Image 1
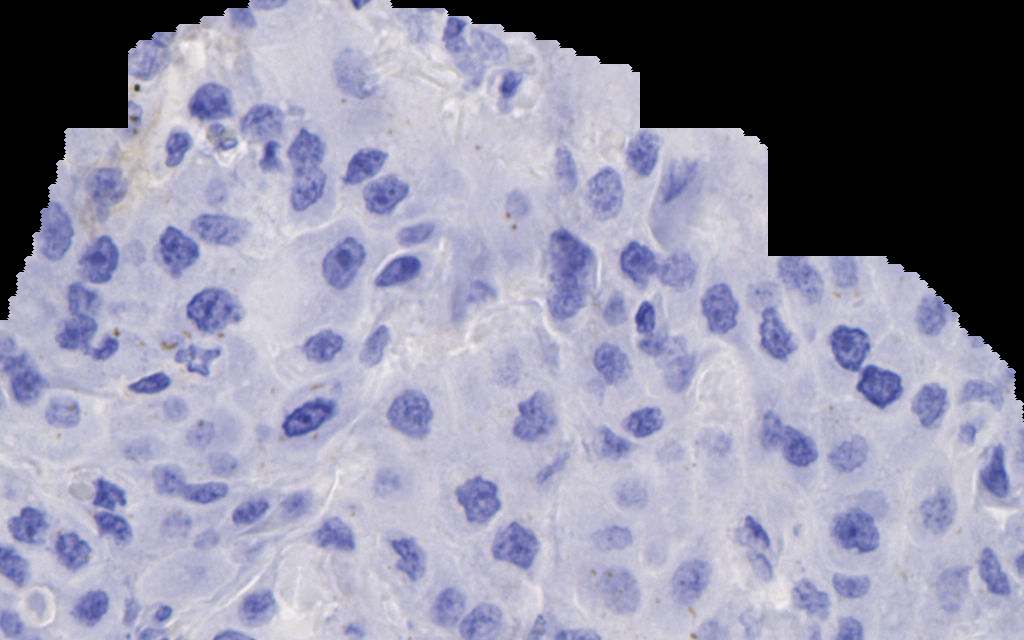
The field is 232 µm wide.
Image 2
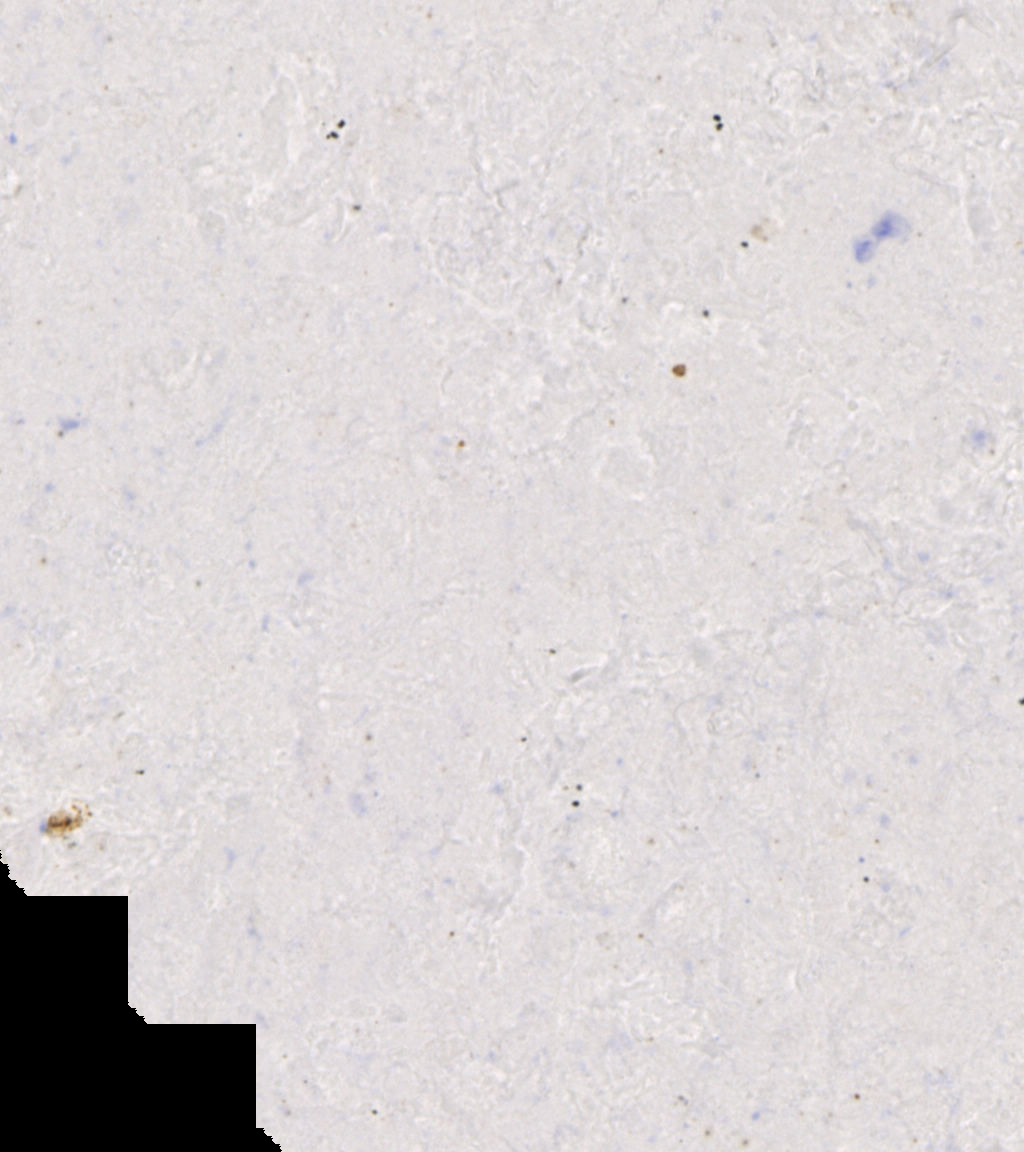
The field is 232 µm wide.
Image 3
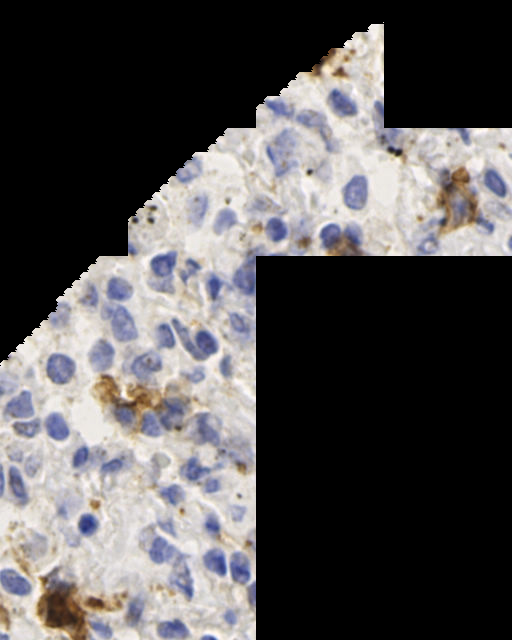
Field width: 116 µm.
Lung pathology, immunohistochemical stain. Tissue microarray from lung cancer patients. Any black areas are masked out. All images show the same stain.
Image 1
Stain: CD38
Tissue: tumor
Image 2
Tissue: necrosis
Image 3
Tissue: alveoli